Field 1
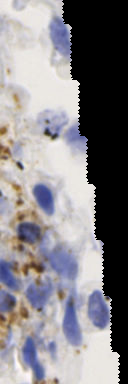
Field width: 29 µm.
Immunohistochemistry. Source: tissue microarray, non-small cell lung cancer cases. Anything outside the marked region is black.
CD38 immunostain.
Tissue type: alveolar tissue.
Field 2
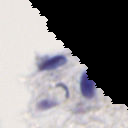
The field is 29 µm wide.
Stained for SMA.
This field shows alveolar tissue.
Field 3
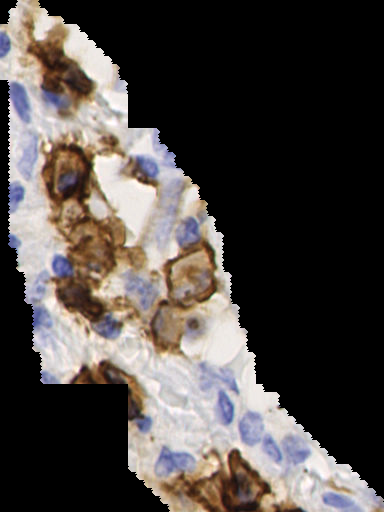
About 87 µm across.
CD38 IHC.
The region was marked as immune cells.